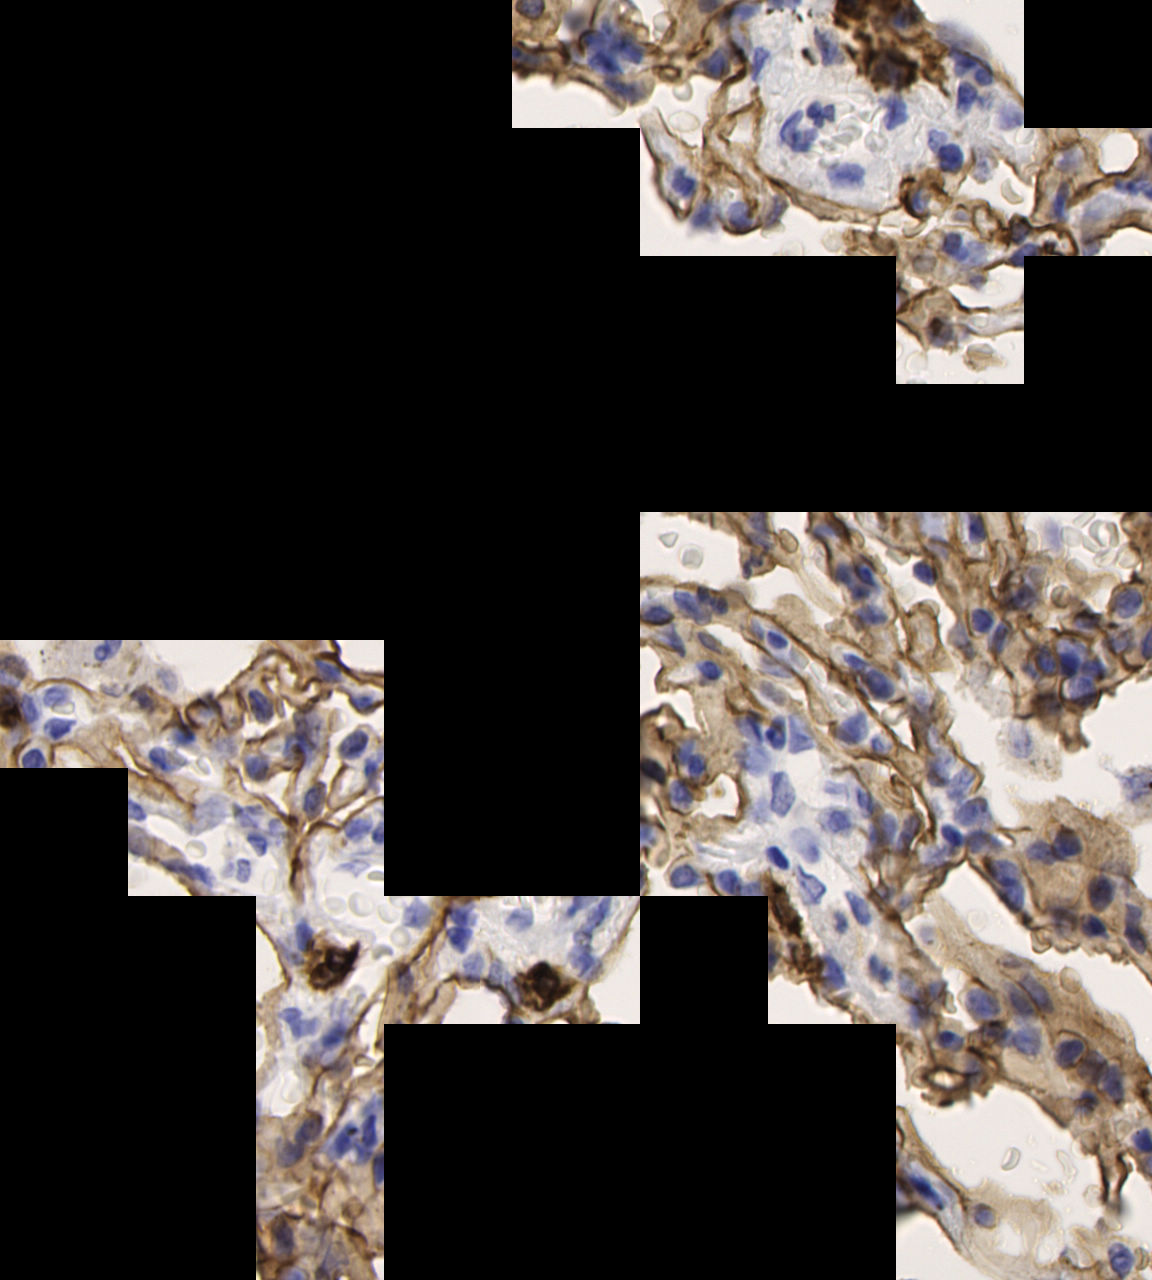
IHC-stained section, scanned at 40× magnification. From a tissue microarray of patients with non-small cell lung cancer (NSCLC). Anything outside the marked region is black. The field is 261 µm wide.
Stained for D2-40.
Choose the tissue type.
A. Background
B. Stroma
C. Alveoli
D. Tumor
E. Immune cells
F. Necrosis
C. Alveoli